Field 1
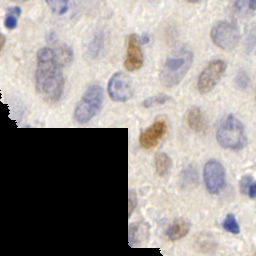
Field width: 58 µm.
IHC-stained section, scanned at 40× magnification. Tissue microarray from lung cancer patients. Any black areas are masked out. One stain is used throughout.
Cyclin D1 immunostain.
Tissue type: tumor.
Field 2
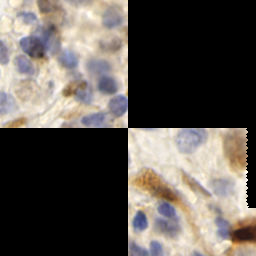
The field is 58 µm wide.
The field consists mainly of alveoli.
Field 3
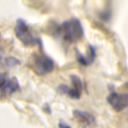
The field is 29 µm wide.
The field consists mainly of alveoli.